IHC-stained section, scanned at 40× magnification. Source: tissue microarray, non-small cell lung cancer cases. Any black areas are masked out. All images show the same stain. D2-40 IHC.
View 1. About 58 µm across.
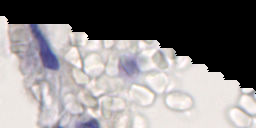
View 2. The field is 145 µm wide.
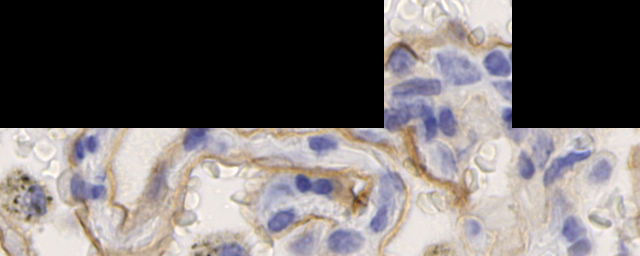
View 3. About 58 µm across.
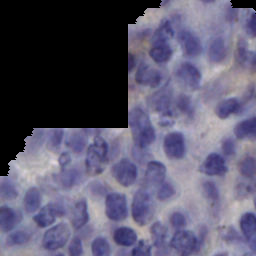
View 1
This field shows alveolar tissue.
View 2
Predominantly alveolar tissue.
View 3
Predominantly immune cells.